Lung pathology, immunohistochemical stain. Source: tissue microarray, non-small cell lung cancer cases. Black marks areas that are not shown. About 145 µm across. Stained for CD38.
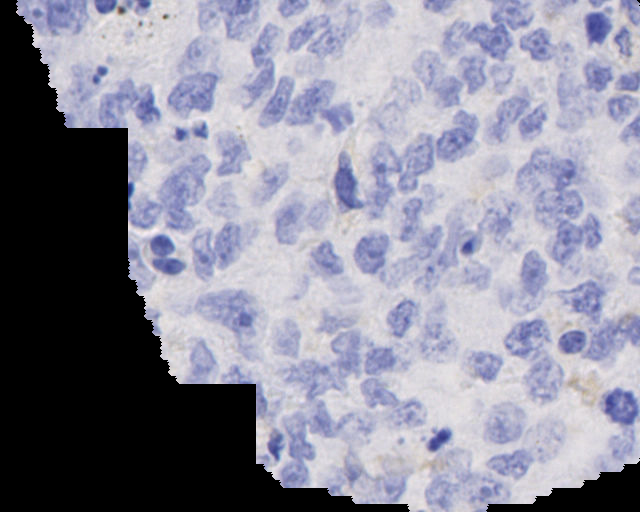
Tissue: tumor